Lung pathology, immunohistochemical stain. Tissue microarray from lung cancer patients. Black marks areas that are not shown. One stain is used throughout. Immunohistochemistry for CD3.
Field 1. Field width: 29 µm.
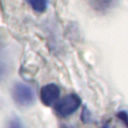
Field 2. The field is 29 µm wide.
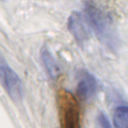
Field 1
Tissue type: alveolar tissue.
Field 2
The field consists mainly of alveolar tissue.